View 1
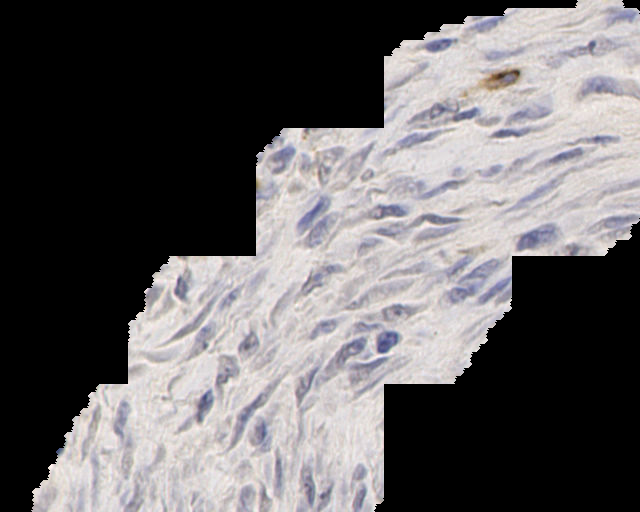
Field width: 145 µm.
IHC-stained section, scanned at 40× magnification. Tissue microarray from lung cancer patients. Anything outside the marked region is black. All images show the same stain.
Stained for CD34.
The region was marked as stroma.
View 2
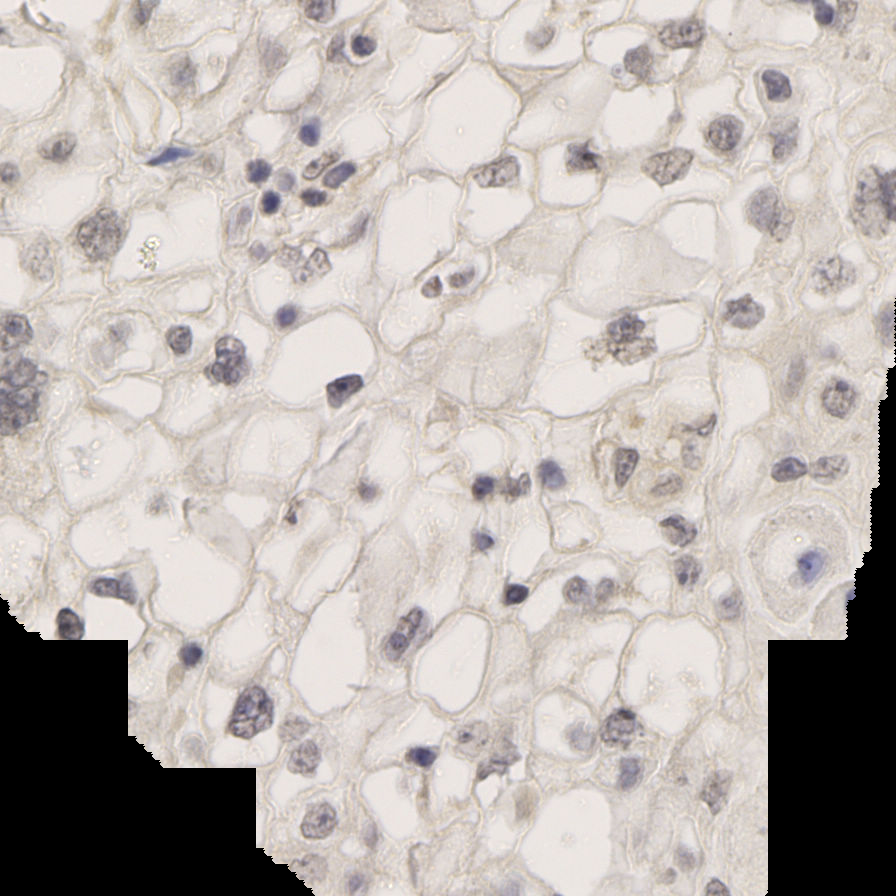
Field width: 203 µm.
Tumor cells.
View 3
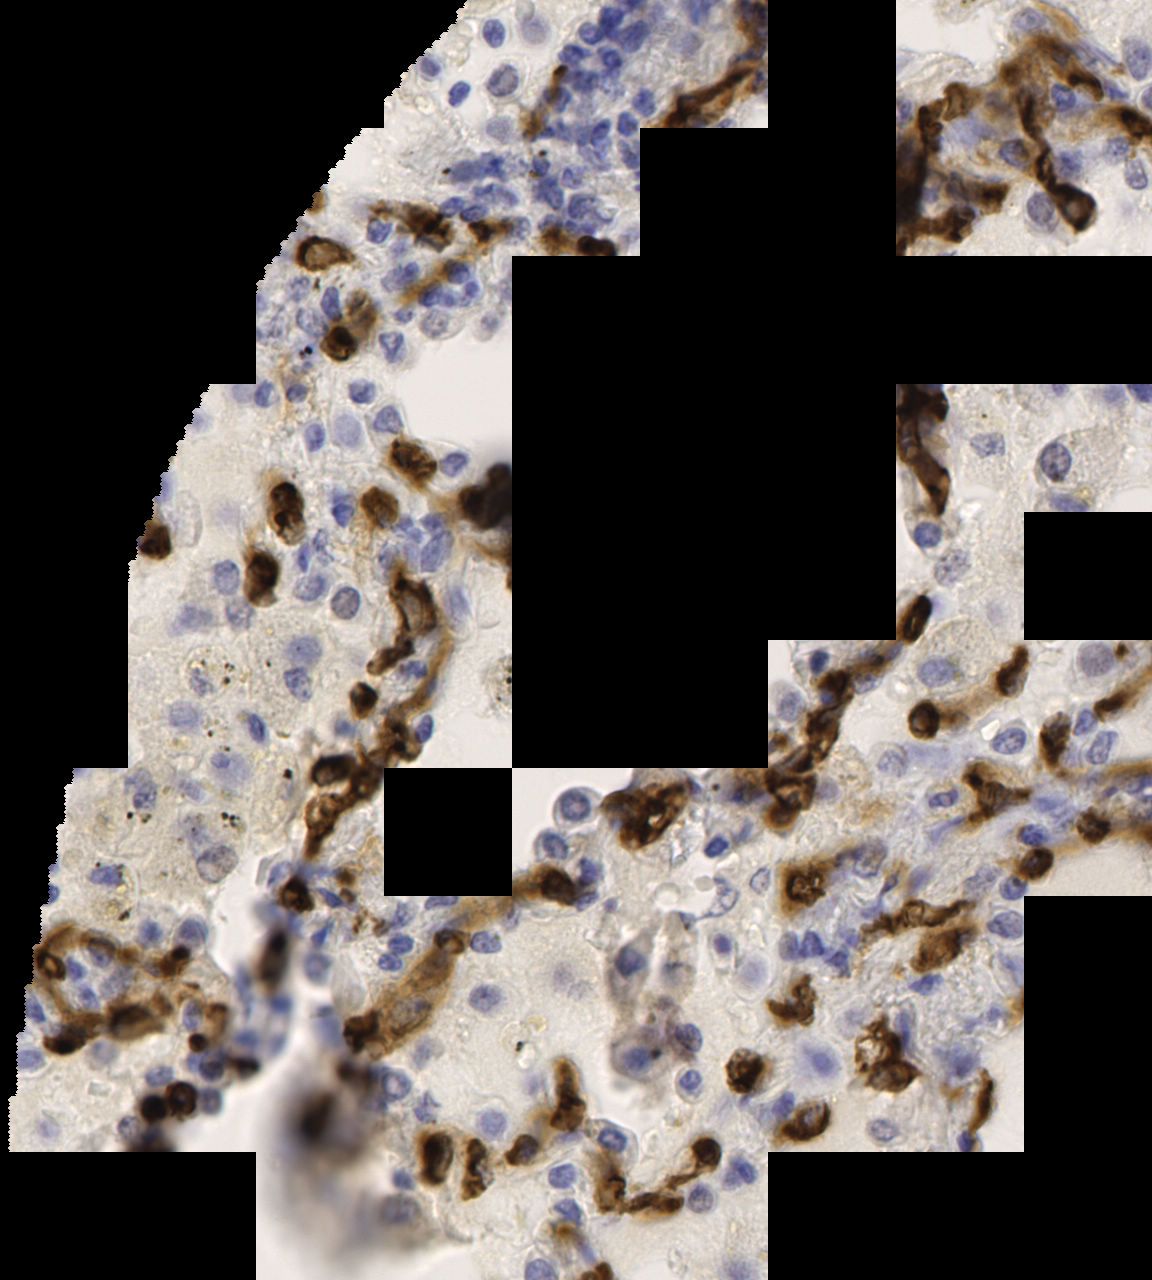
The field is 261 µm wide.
The field consists mainly of alveolar tissue.